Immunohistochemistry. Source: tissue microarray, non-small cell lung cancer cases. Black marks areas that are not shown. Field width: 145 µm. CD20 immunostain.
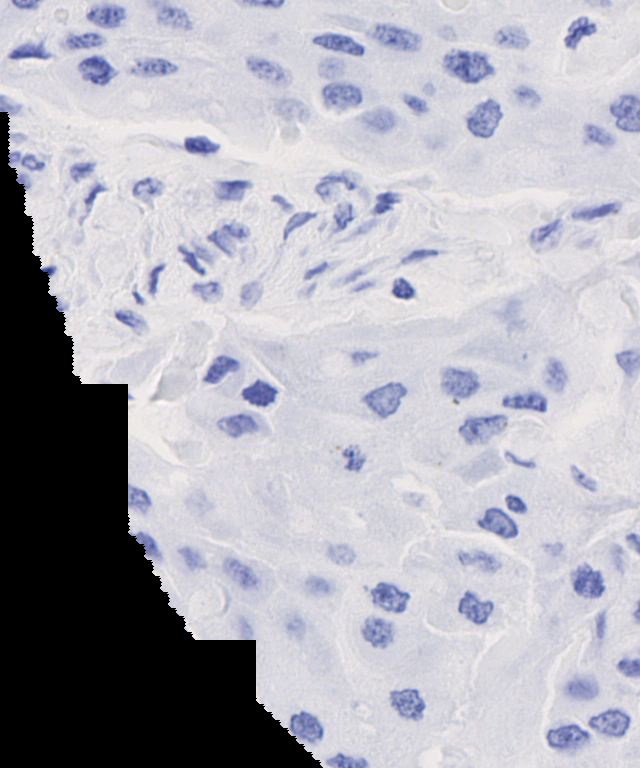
{"tissue": "tumor"}